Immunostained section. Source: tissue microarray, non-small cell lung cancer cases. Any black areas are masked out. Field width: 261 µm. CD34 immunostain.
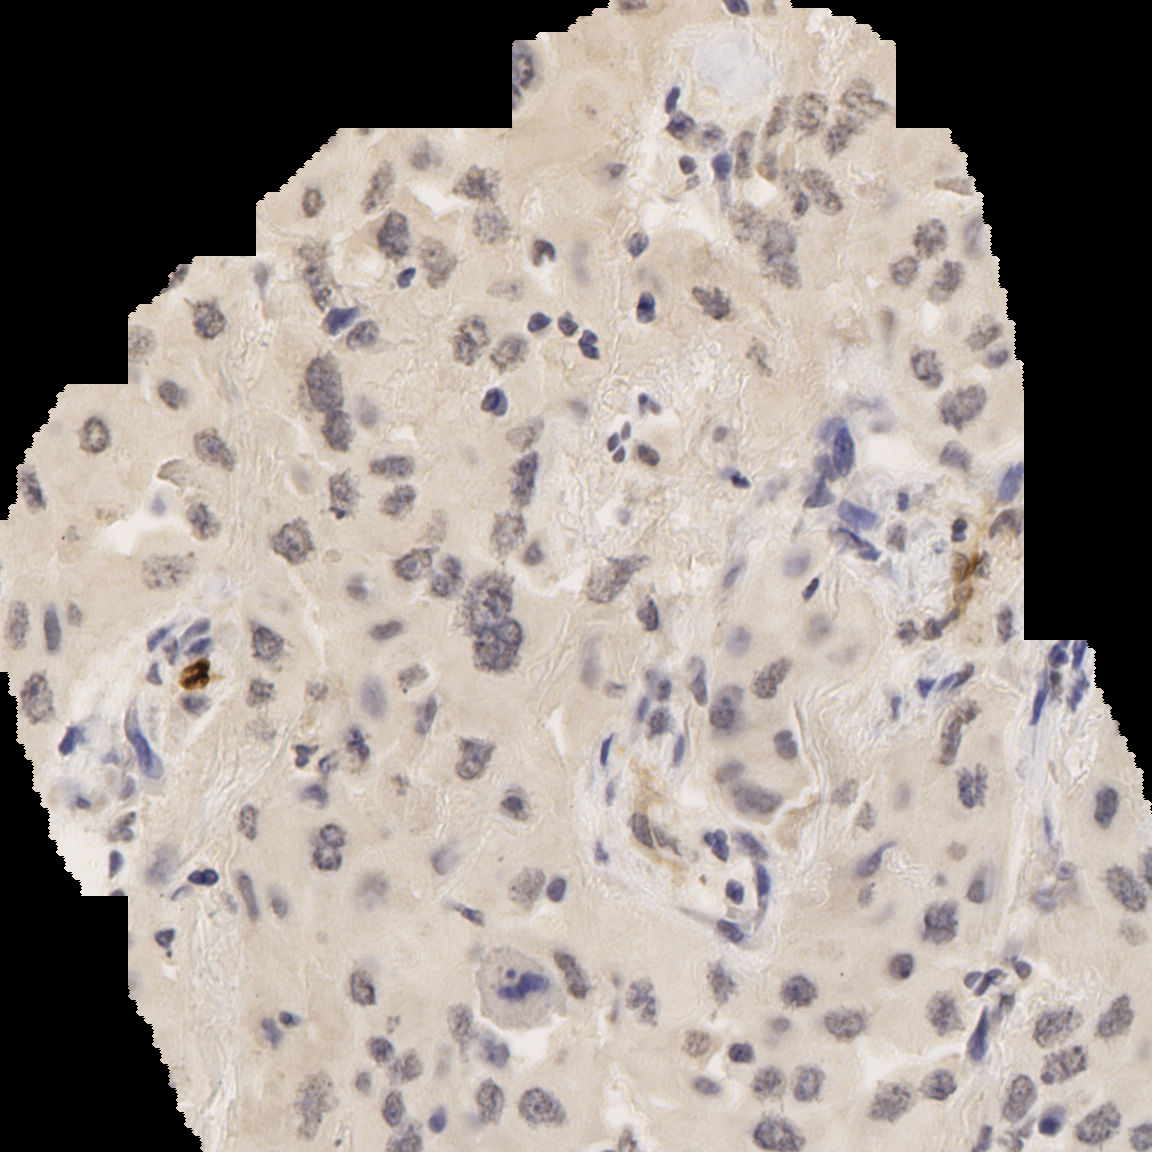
The field consists mainly of tumor.